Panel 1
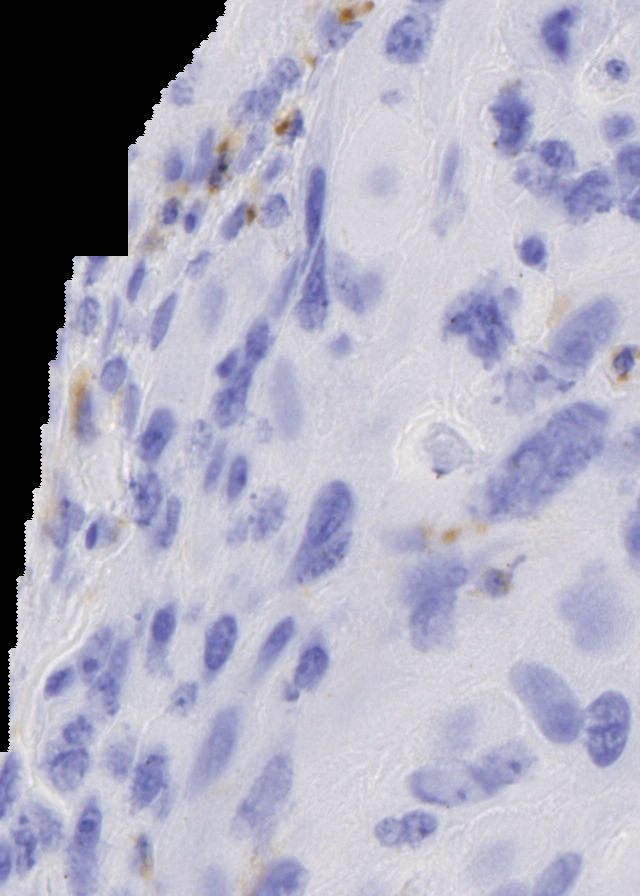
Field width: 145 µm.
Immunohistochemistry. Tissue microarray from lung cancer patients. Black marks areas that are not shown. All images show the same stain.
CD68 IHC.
This field shows tumor tissue.
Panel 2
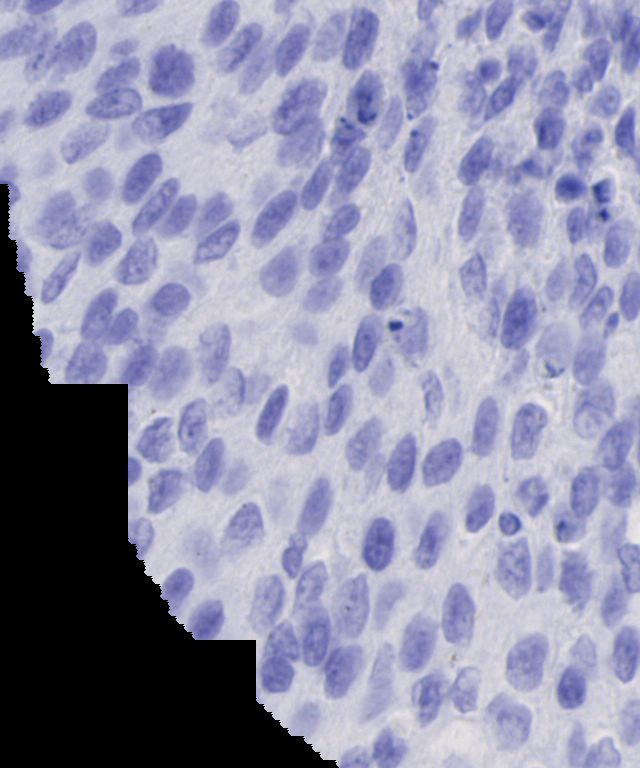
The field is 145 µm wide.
The region was marked as tumor tissue.